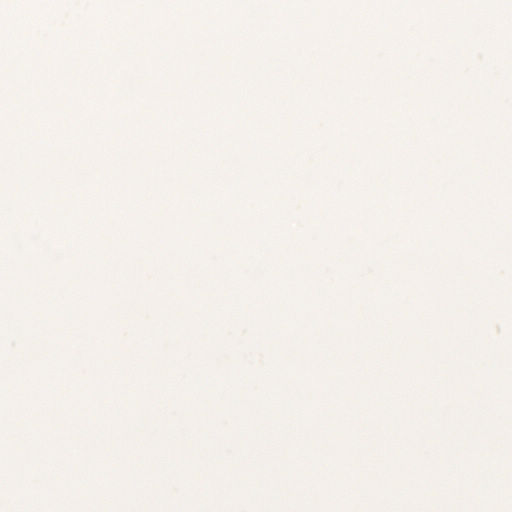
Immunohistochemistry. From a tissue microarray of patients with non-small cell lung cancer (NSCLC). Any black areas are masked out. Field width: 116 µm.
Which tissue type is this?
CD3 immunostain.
Background.